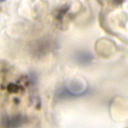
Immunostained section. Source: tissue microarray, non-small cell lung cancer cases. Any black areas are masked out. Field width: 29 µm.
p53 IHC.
{"tissue": "alveoli"}